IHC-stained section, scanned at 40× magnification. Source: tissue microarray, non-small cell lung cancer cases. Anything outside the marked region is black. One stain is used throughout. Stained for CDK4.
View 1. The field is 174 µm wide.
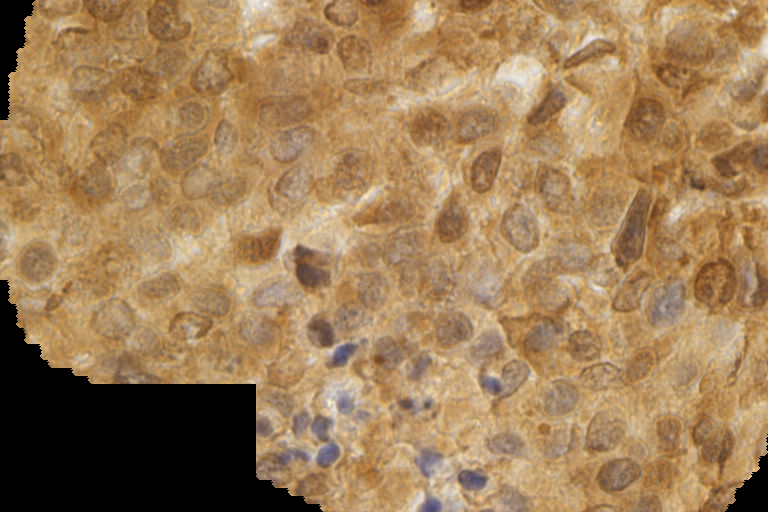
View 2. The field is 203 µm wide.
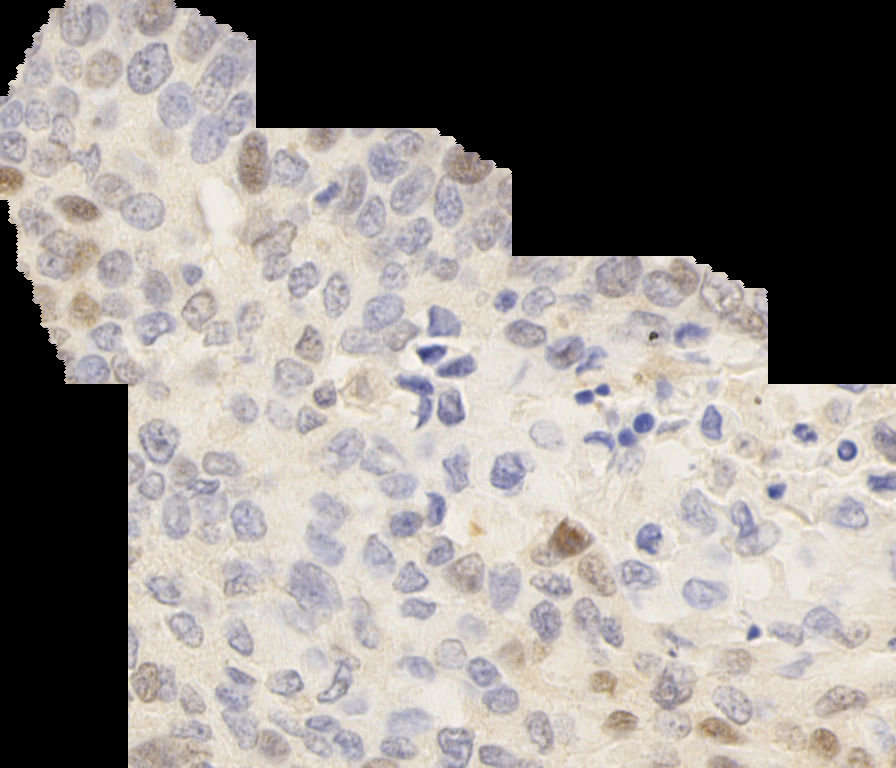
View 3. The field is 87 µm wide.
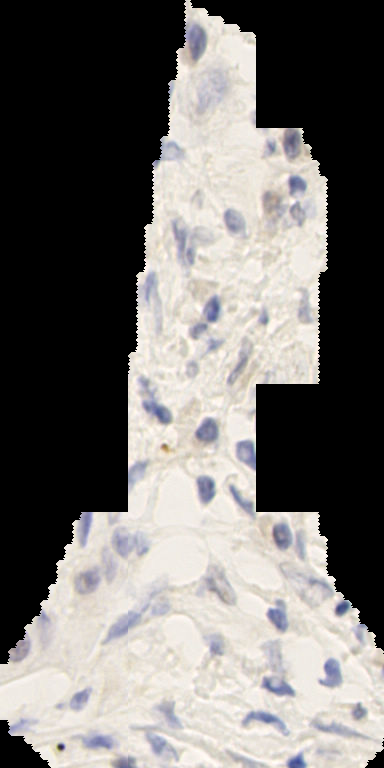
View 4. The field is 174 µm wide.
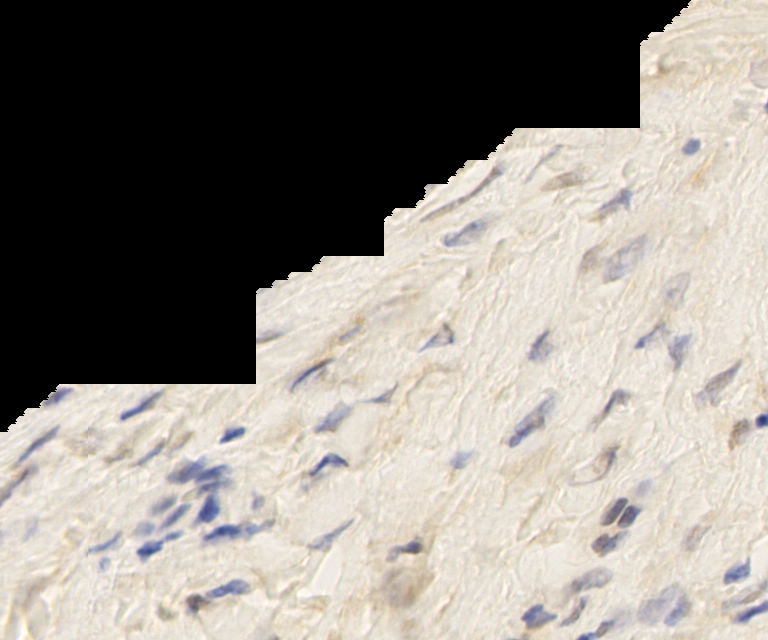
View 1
Predominantly tumor.
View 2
This field shows tumor.
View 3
This field shows stromal tissue.
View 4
Predominantly stromal tissue.